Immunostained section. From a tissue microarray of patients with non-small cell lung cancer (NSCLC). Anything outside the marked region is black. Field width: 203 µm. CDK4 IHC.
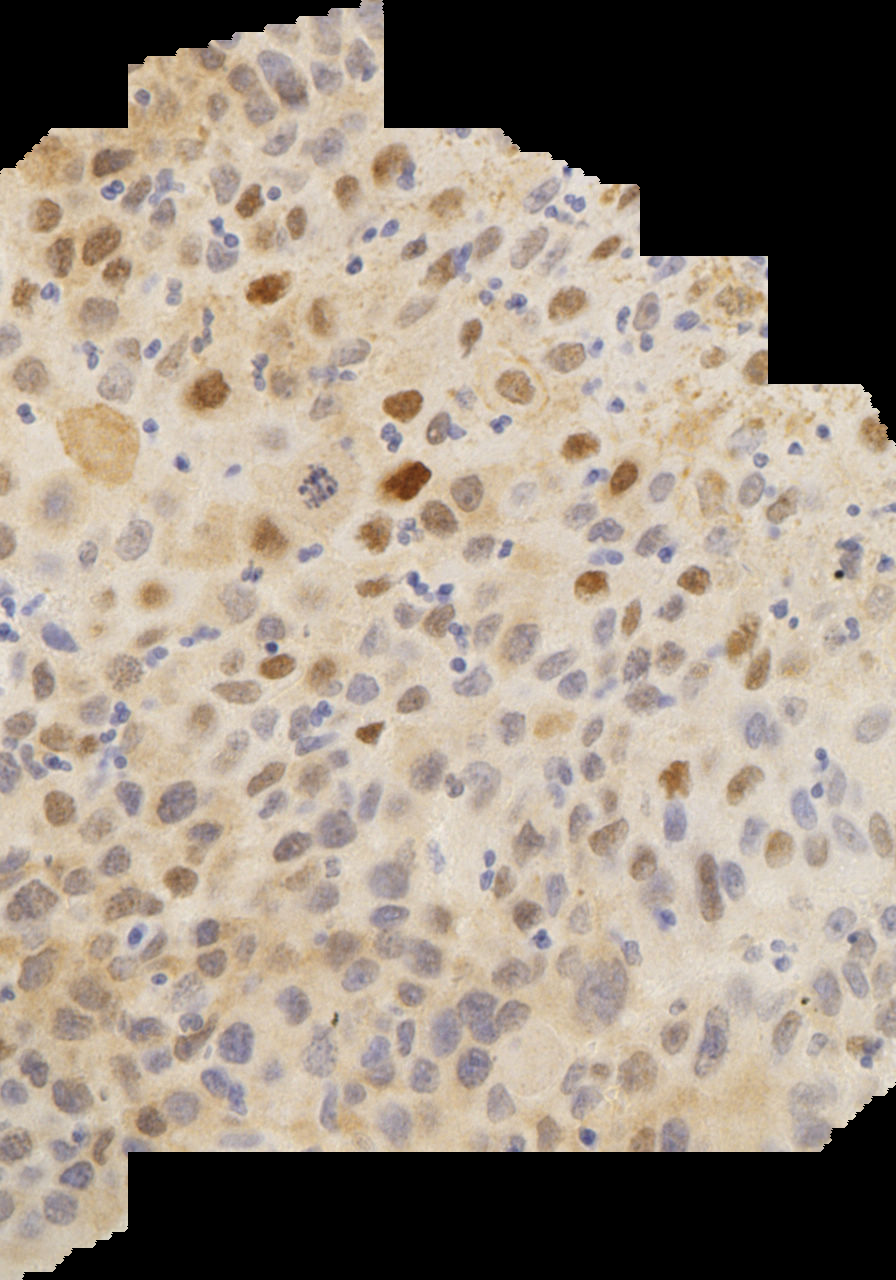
Predominantly tumor.